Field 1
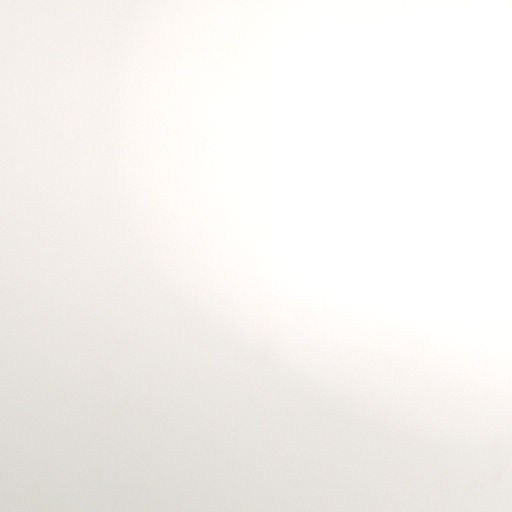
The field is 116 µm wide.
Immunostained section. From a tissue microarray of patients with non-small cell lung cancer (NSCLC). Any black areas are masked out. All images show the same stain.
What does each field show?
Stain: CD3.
Background.
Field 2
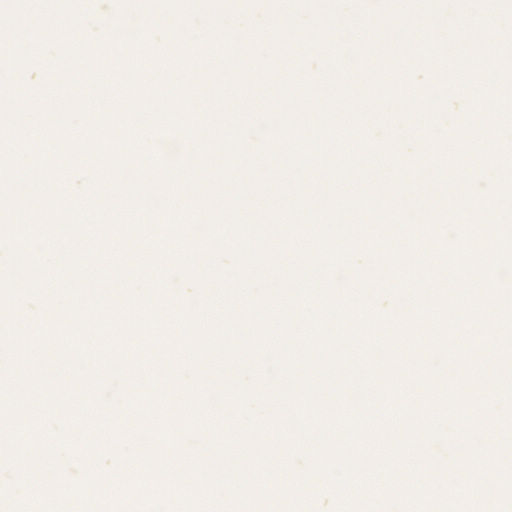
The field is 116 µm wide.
Background.
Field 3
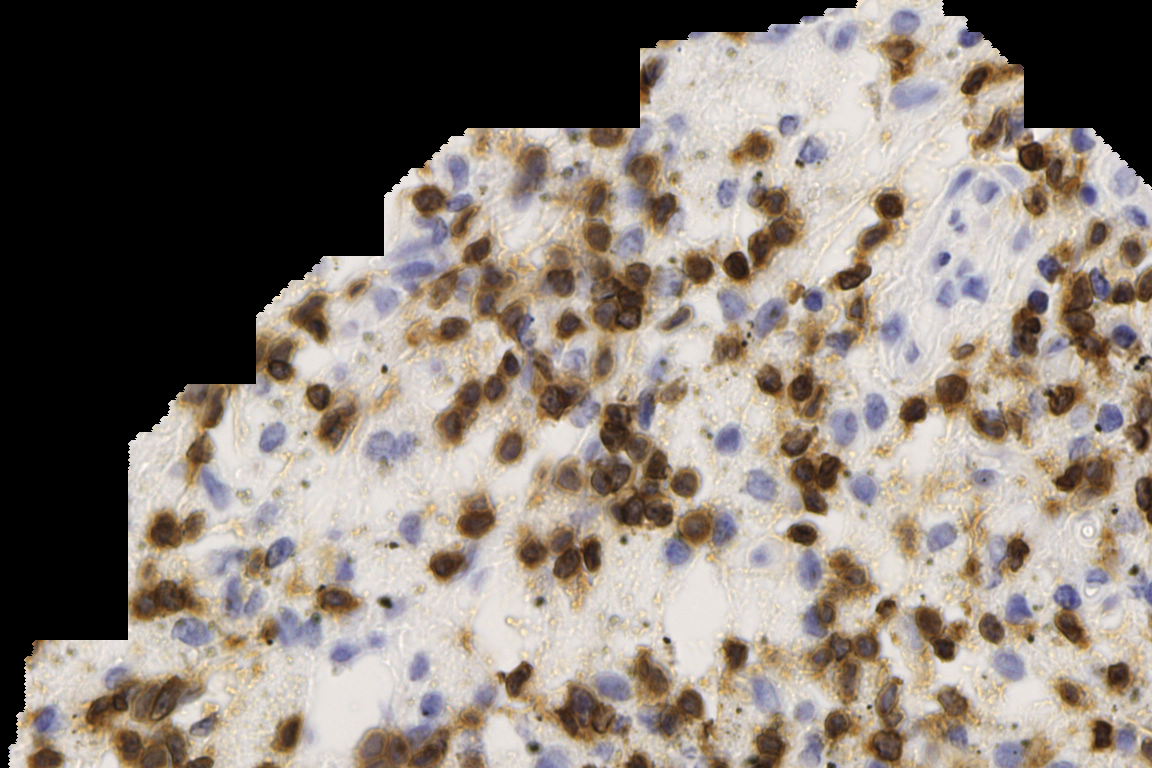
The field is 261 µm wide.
Immune cells.
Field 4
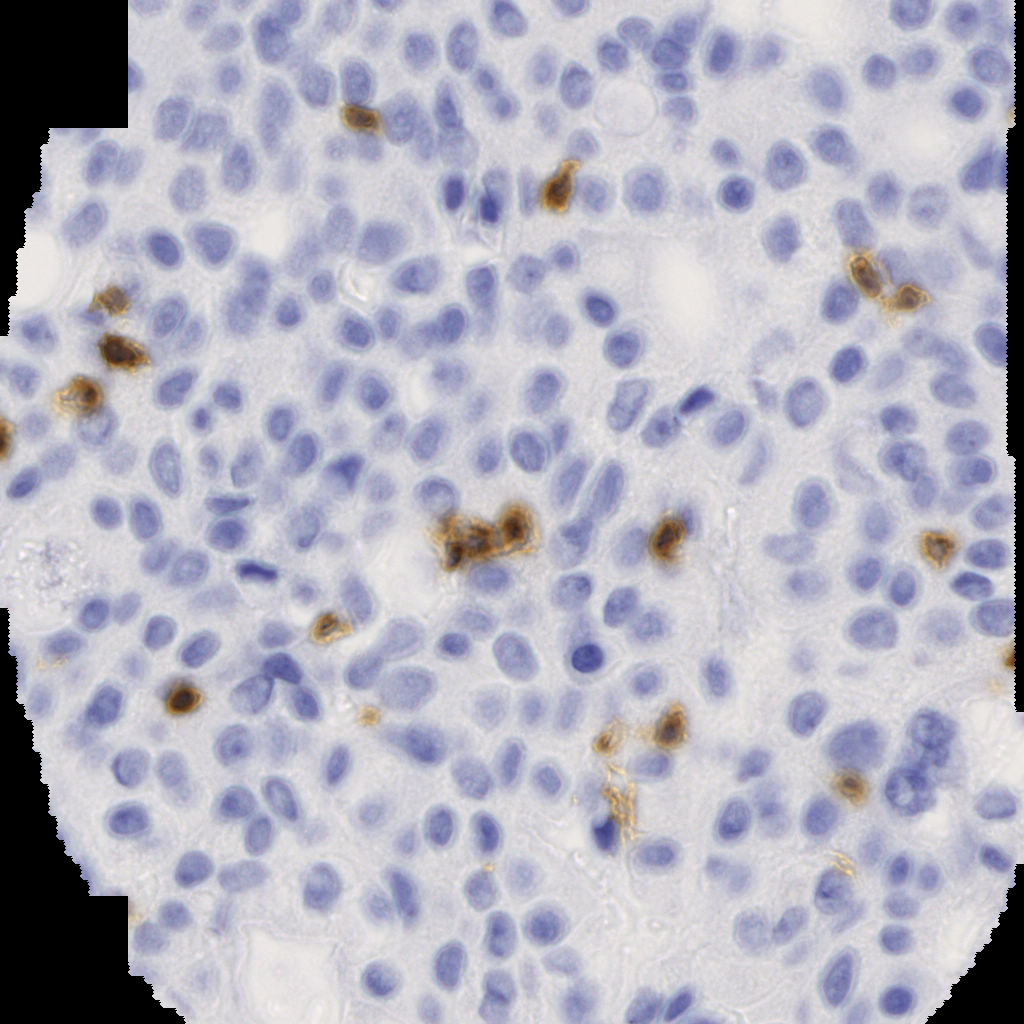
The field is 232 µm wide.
Tumor.